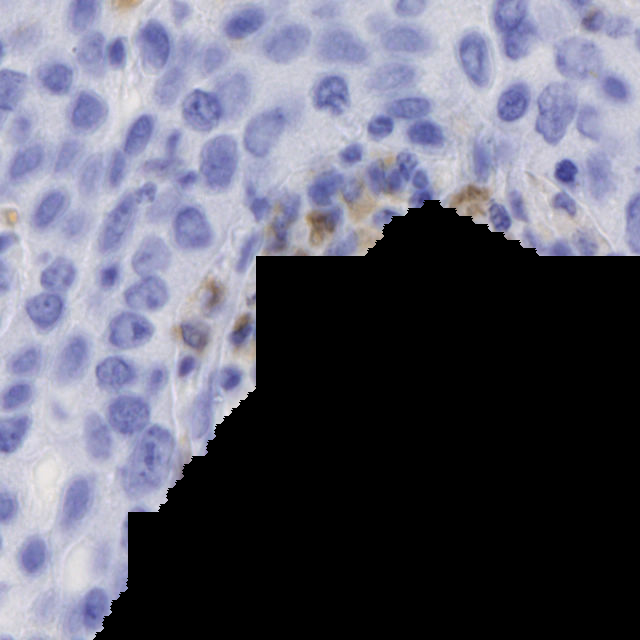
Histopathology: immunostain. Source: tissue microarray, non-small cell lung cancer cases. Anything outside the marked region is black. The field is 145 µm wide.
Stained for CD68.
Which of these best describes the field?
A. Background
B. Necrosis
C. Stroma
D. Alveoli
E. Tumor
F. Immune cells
E. Tumor